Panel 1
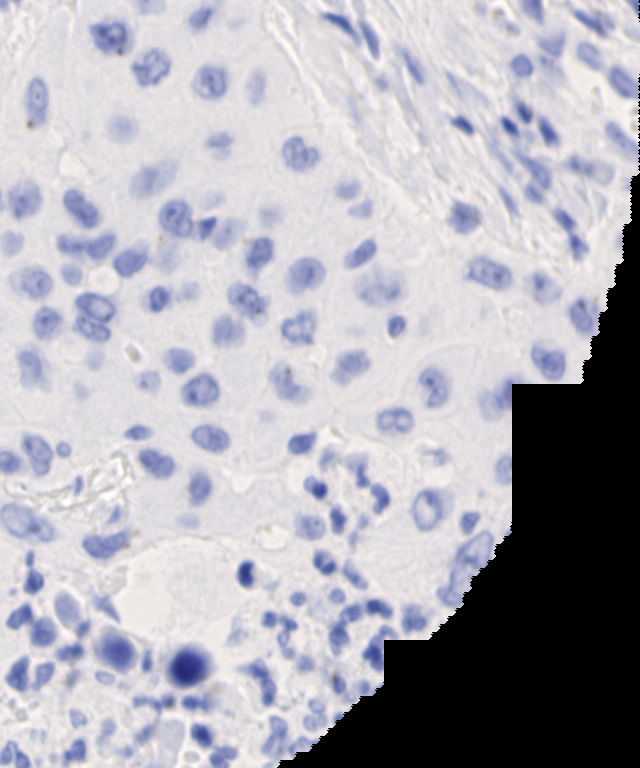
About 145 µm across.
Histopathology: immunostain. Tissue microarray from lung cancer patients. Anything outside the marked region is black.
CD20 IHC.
Tumor.
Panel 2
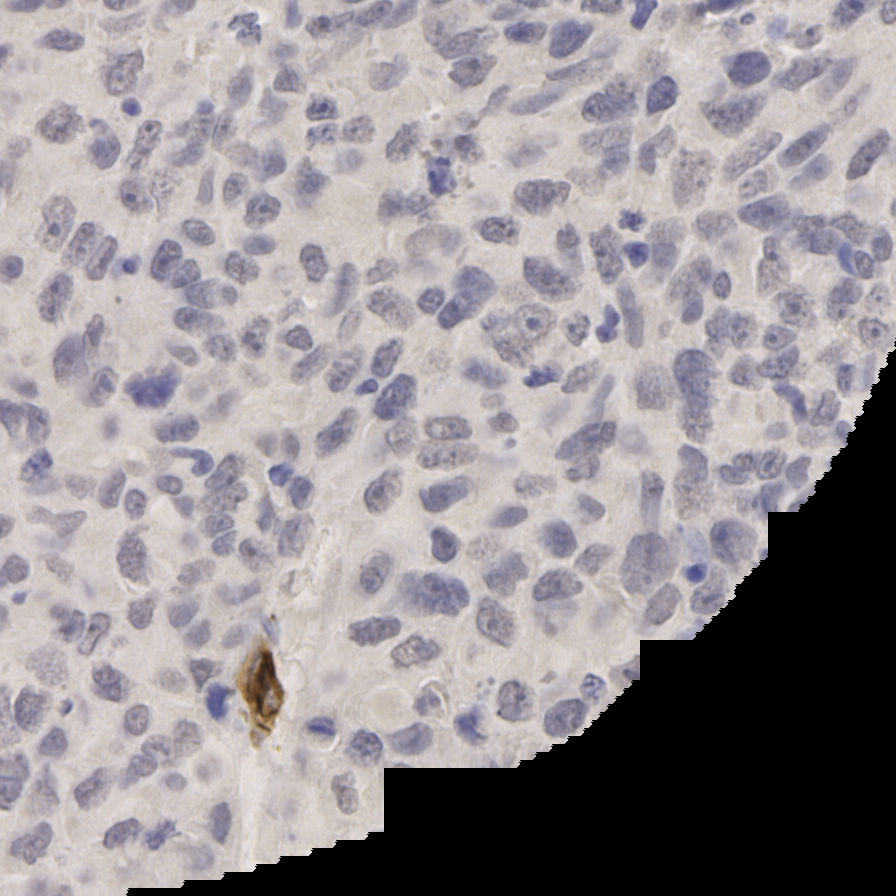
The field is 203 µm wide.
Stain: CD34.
The field consists mainly of tumor.